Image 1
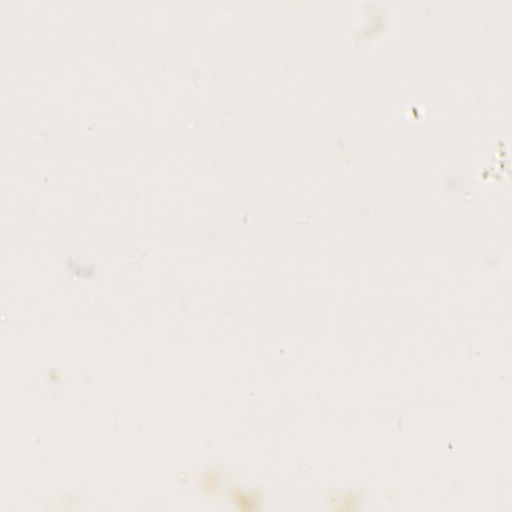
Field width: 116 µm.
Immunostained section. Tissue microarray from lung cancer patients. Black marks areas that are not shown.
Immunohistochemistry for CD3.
Tissue type: background.
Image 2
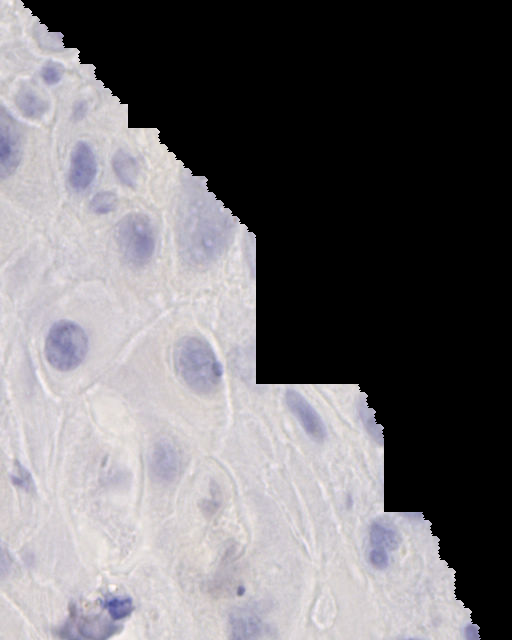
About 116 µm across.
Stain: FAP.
Tumor cells.
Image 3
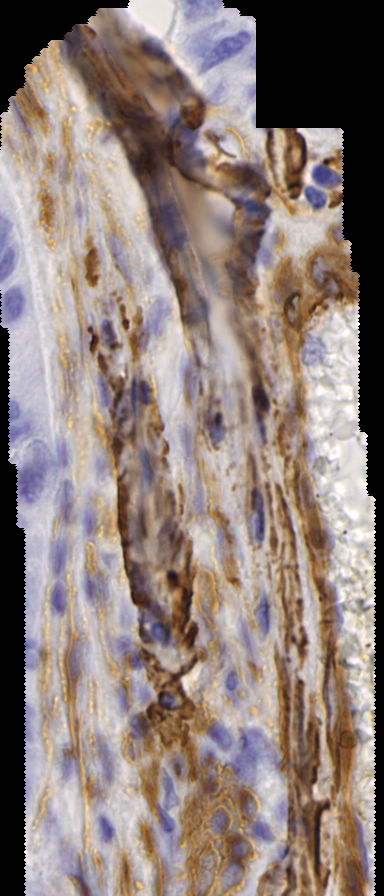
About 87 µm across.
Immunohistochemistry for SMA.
The field consists mainly of stroma.